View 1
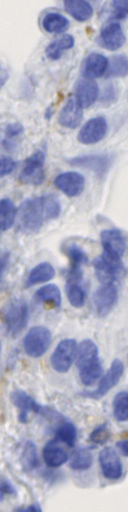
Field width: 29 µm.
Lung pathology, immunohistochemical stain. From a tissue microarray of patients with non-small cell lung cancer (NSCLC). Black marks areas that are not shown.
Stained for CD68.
The field consists mainly of alveoli.
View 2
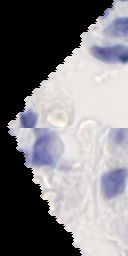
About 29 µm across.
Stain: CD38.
The region was marked as alveoli.
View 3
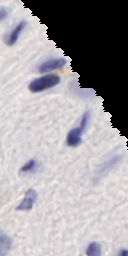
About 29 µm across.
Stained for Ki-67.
Tissue type: stromal tissue.
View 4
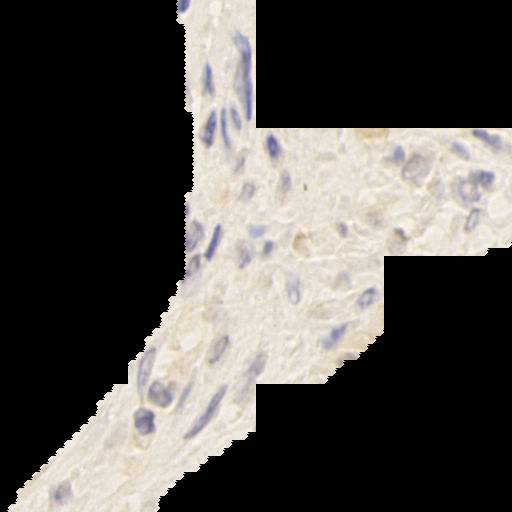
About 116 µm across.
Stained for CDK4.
Tissue type: stromal tissue.